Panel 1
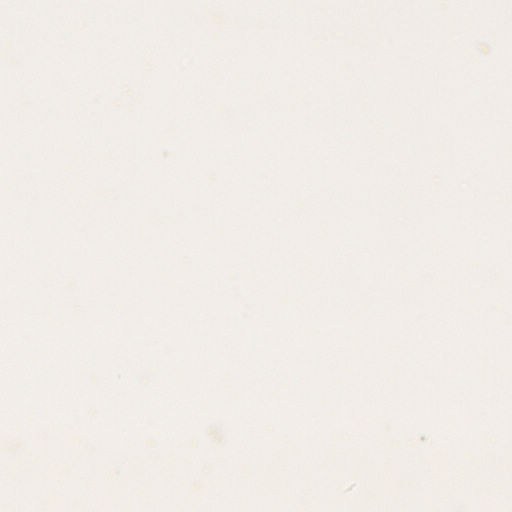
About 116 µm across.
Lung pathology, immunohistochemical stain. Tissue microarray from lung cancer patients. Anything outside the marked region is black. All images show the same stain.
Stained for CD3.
Background.
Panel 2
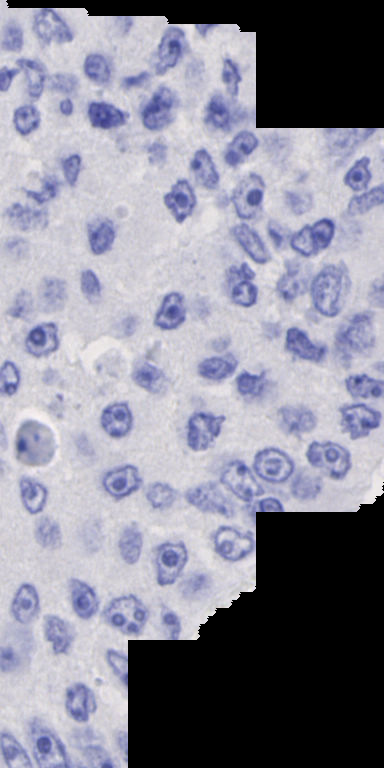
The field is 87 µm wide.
Predominantly tumor.